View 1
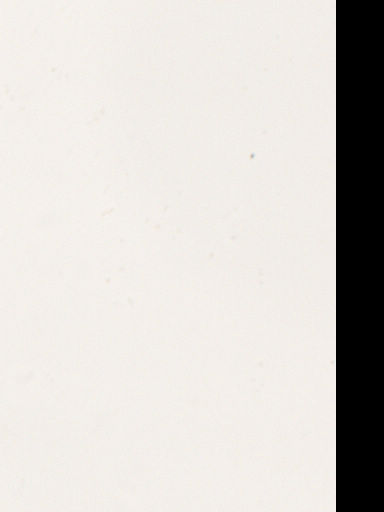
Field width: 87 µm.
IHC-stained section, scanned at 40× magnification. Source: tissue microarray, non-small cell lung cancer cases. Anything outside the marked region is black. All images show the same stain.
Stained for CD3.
{"tissue": "background"}
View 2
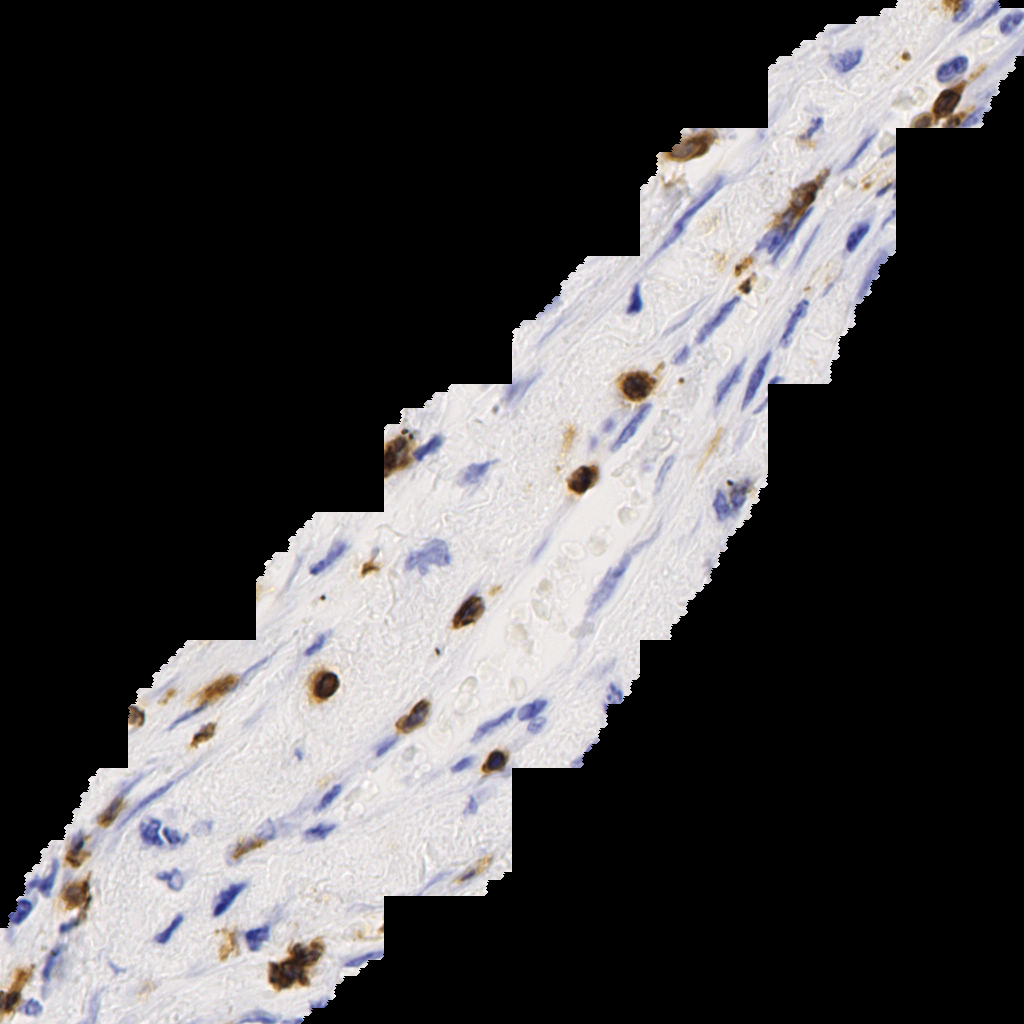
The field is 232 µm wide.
{"tissue": "stroma"}